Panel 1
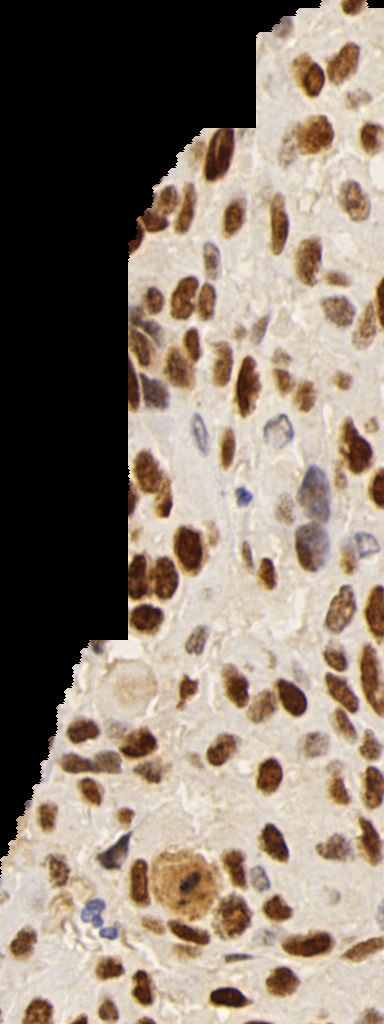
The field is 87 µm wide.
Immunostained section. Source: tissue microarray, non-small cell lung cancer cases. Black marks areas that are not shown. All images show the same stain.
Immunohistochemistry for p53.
{"tissue": "tumor"}
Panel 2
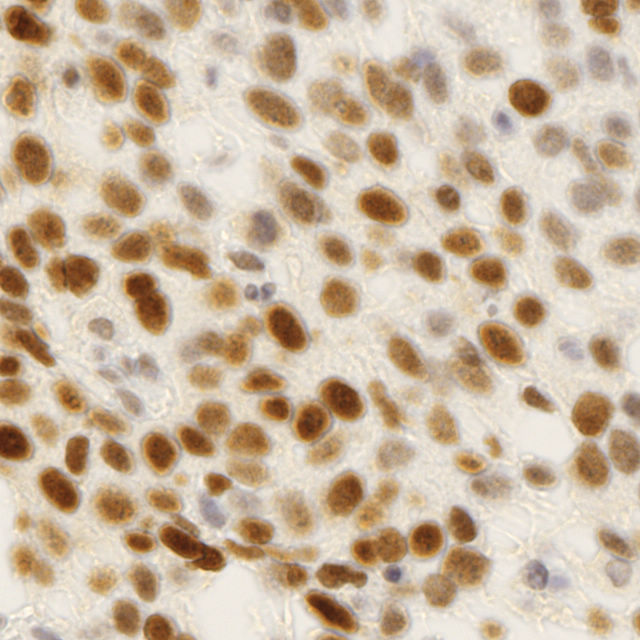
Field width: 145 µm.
{"tissue": "tumor"}
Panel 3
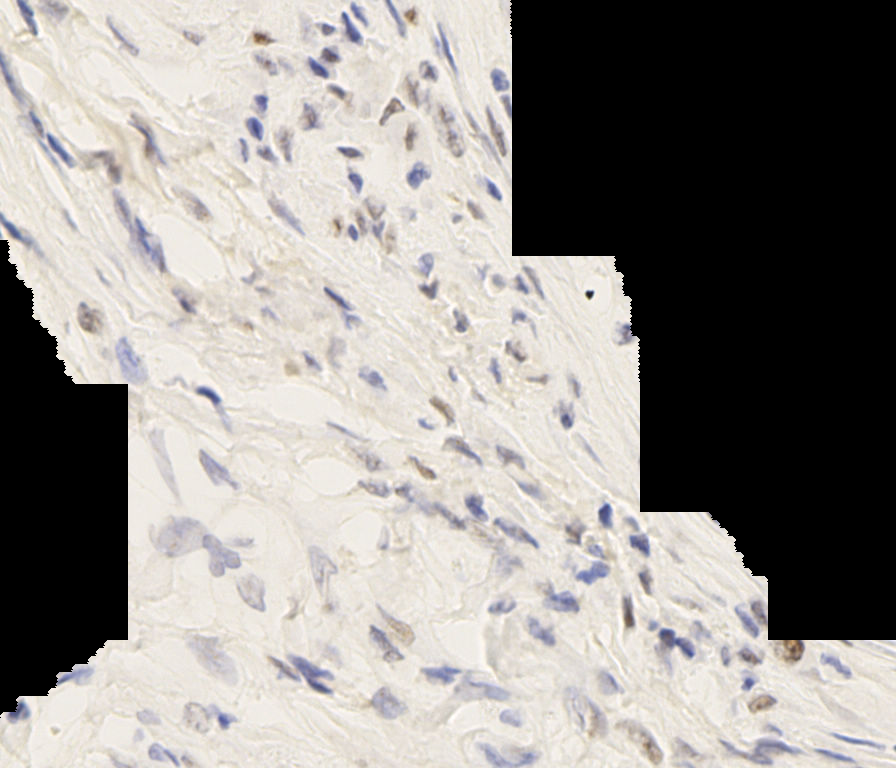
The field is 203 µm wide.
{"tissue": "stroma"}
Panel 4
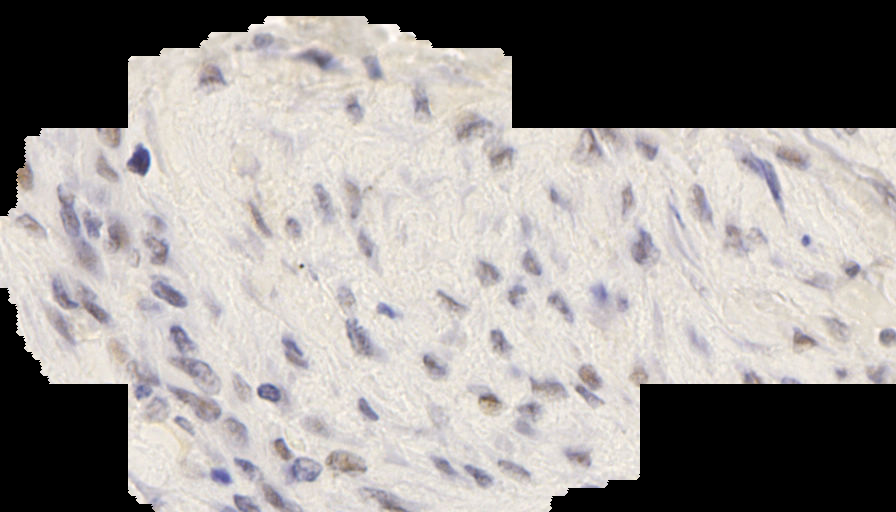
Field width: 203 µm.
{"tissue": "stroma"}
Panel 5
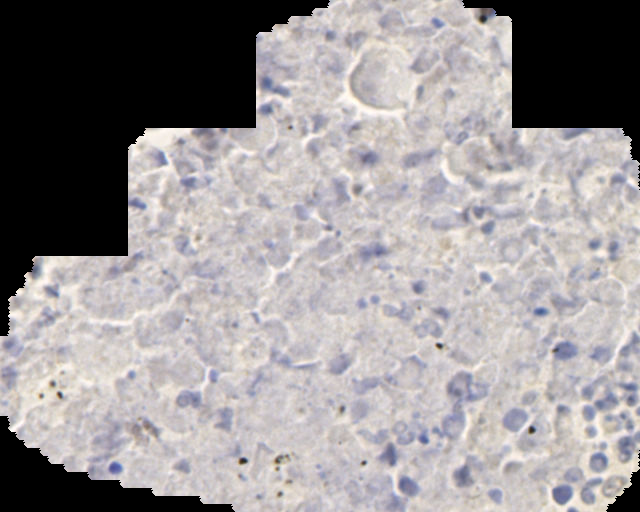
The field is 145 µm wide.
{"tissue": "necrosis"}